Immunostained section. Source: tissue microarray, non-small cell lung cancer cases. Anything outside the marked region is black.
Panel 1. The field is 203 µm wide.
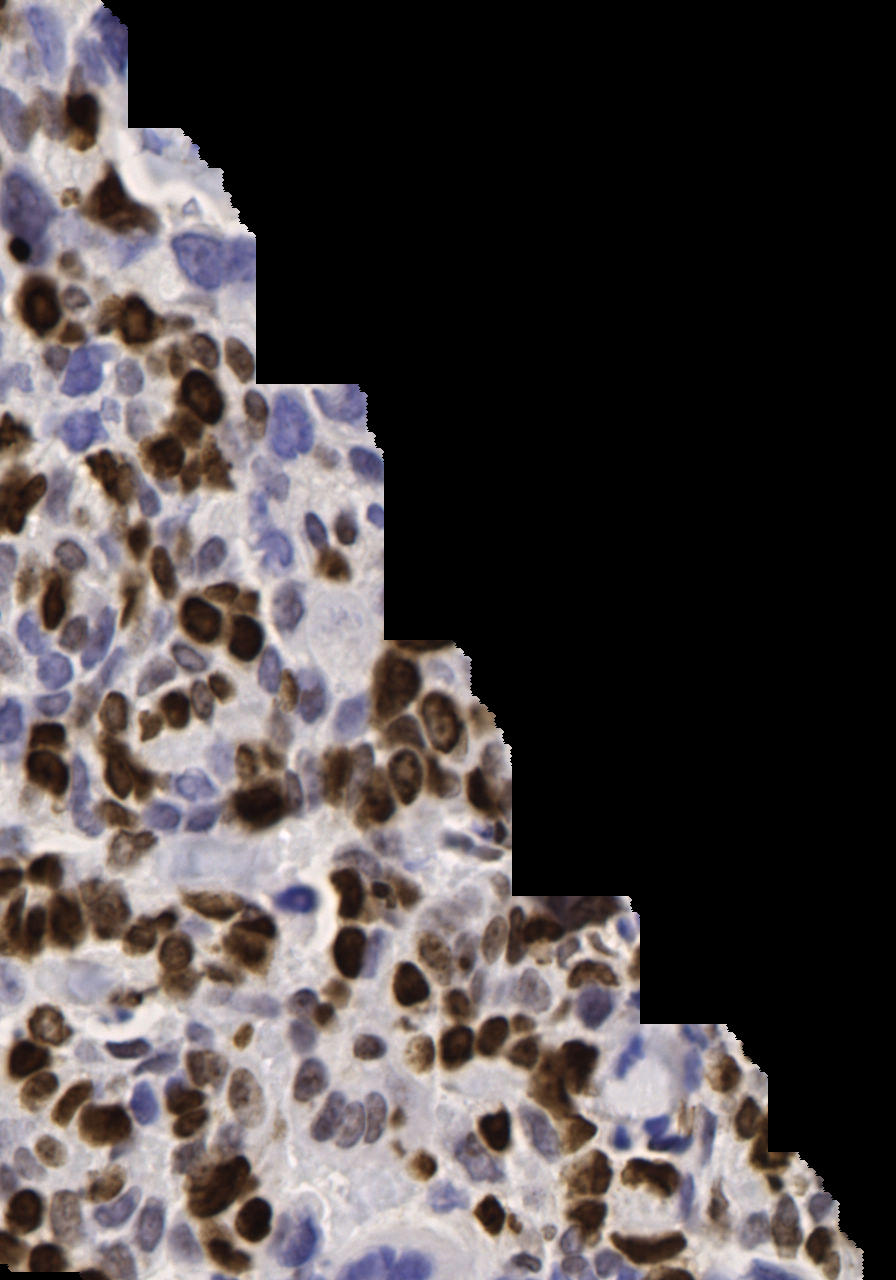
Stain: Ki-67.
This field shows tumor cells.
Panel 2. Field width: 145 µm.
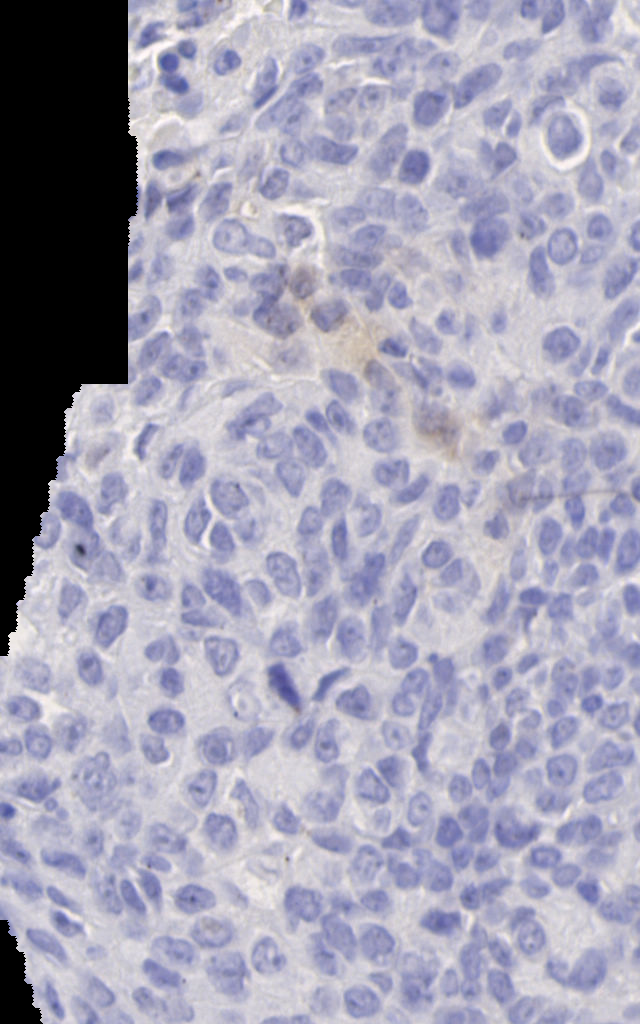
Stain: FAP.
The region was marked as tumor cells.
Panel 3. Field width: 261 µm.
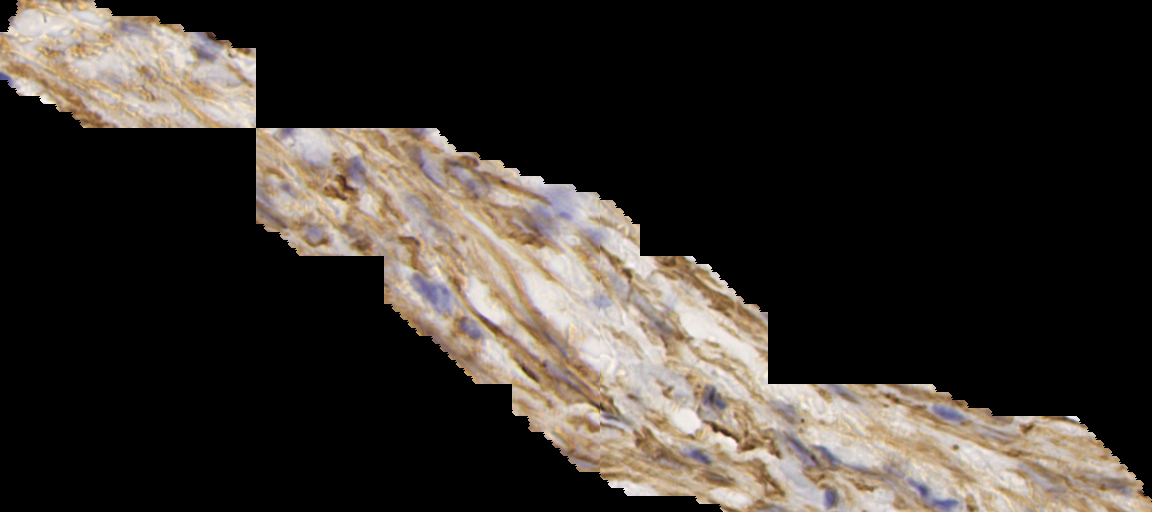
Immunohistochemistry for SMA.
Tissue type: stromal tissue.
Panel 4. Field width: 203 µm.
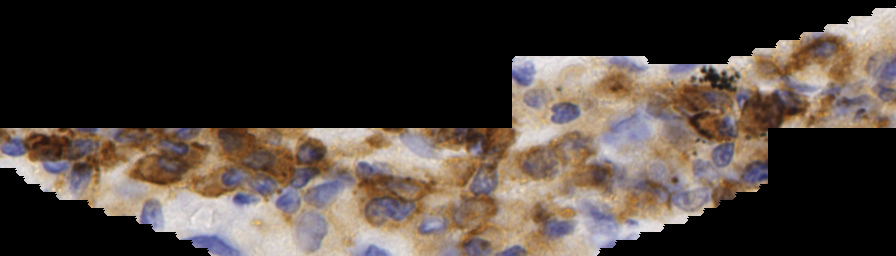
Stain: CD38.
Predominantly immune cells.